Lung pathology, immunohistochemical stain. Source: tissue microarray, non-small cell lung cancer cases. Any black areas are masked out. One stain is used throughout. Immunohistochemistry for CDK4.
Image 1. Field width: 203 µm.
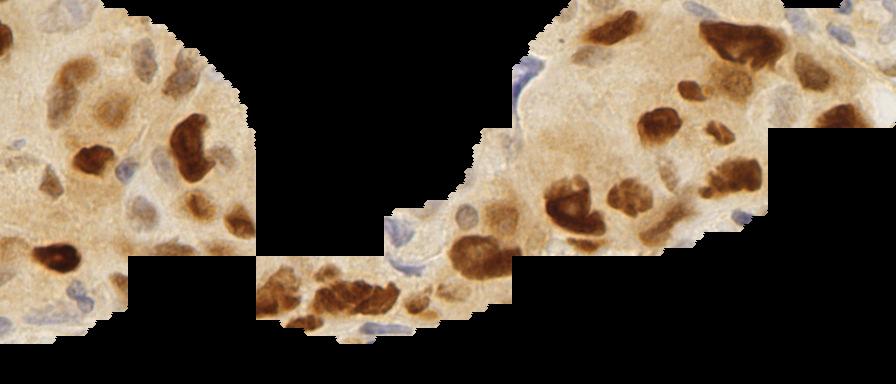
{"tissue": "tumor"}
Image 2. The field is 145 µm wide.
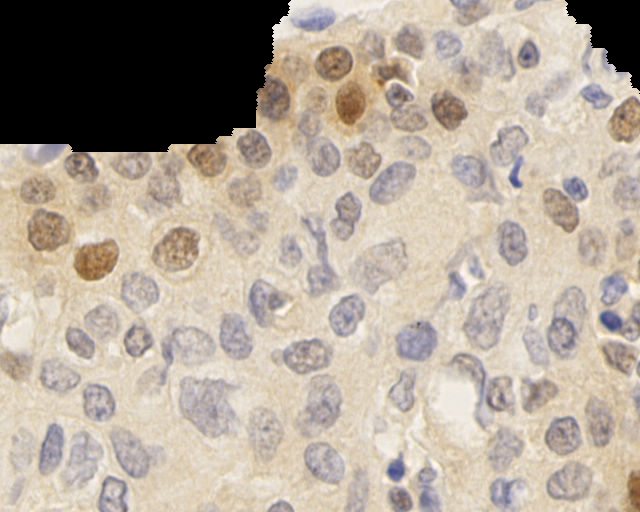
{"tissue": "tumor"}
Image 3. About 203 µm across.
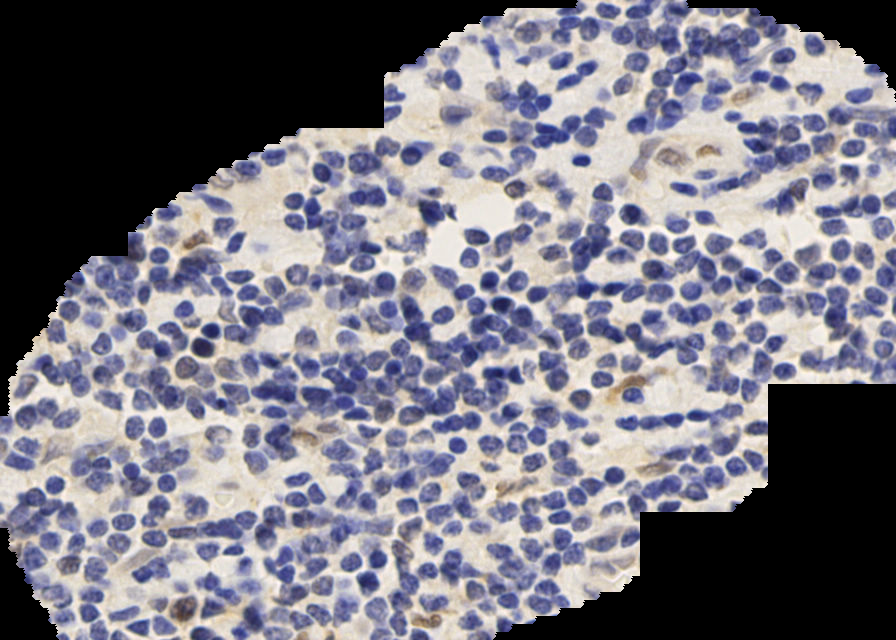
{"tissue": "immune cells"}
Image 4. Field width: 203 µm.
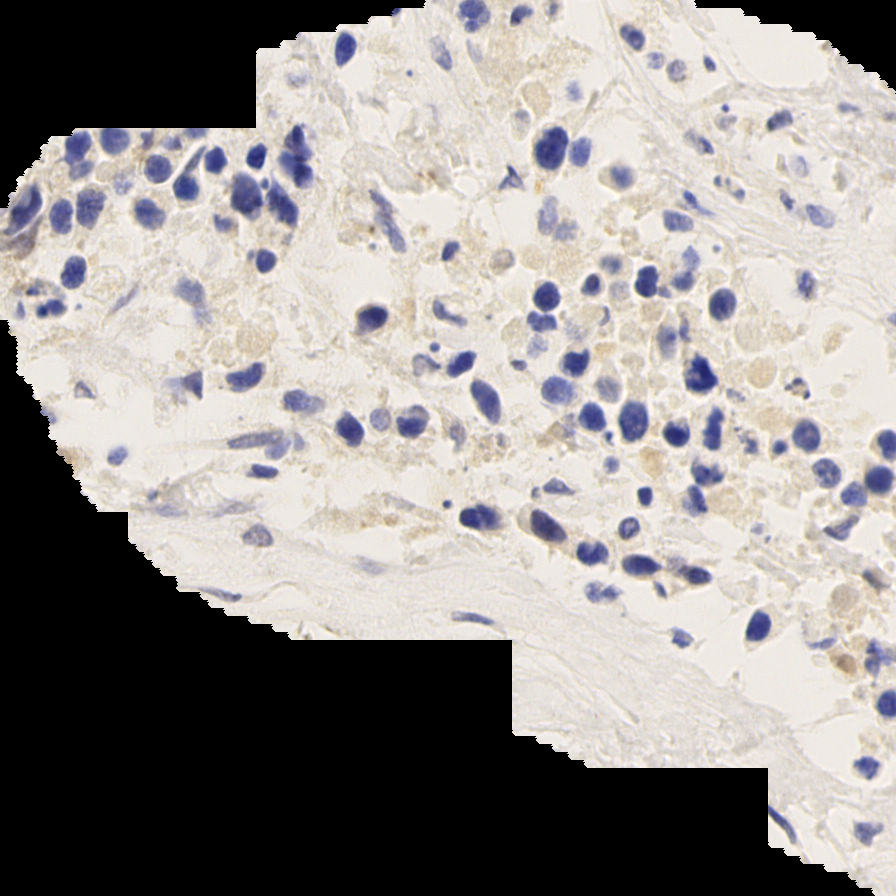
{"tissue": "stroma"}